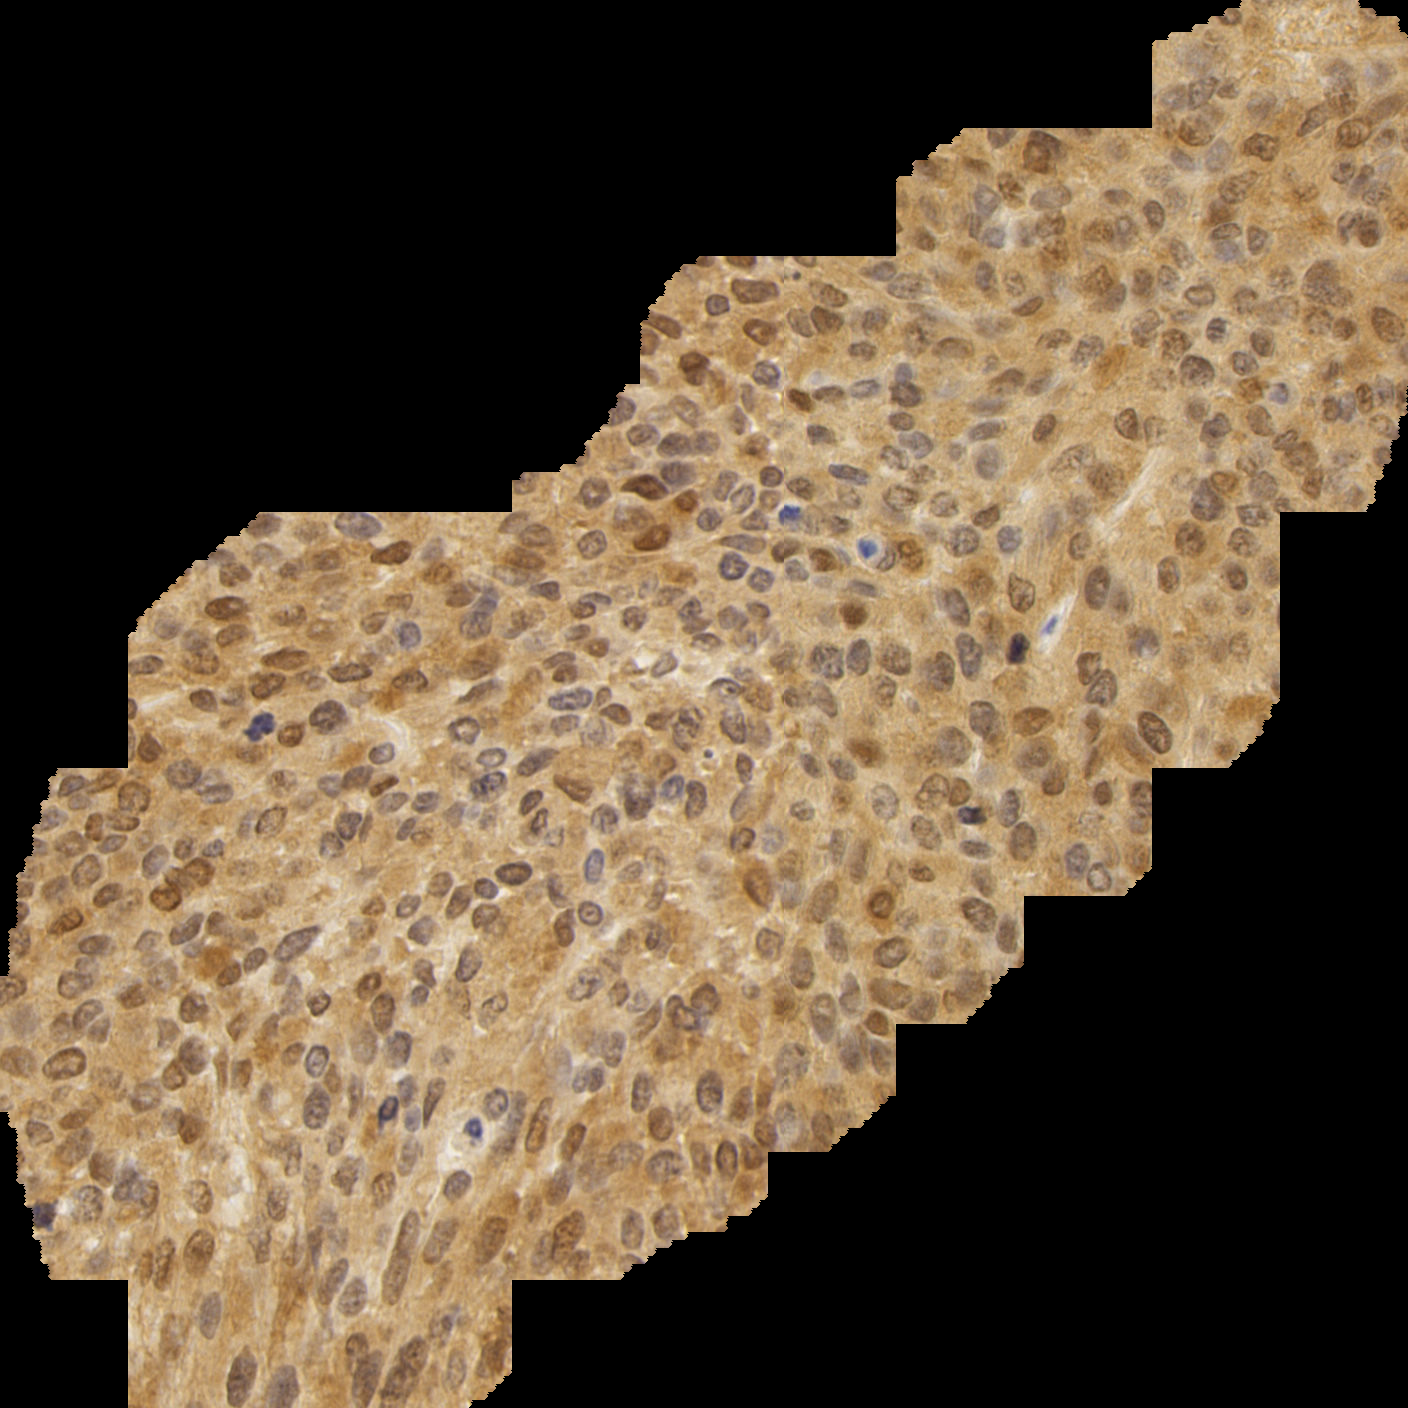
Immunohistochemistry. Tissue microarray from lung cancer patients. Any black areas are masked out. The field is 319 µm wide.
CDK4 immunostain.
Tumor.